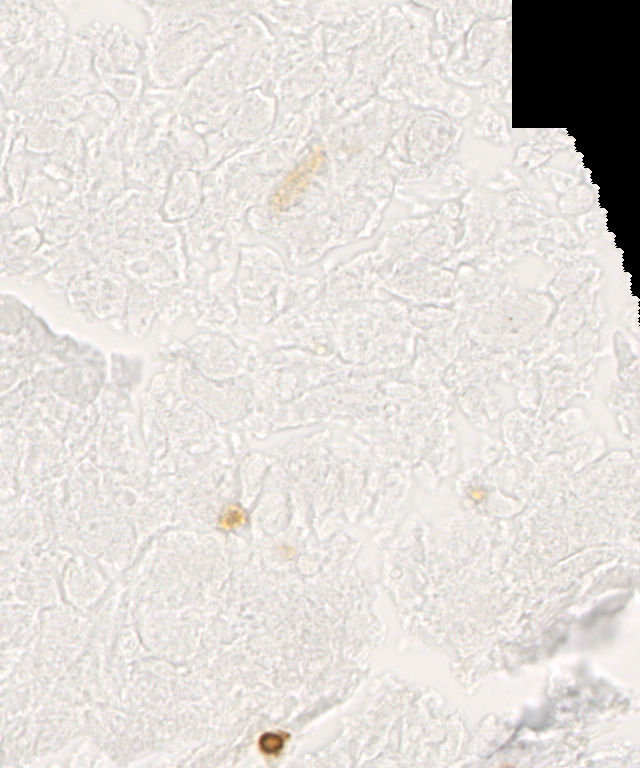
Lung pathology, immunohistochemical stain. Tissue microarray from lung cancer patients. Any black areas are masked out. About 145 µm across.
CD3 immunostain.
This field shows necrotic tissue.